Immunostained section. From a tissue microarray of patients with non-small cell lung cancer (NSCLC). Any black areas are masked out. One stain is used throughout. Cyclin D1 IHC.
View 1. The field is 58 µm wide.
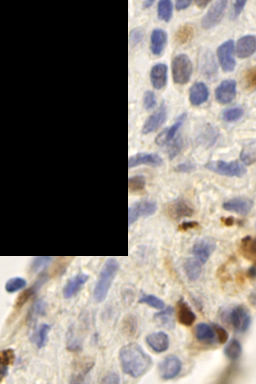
Predominantly alveoli.
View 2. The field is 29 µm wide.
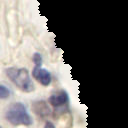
Predominantly alveoli.
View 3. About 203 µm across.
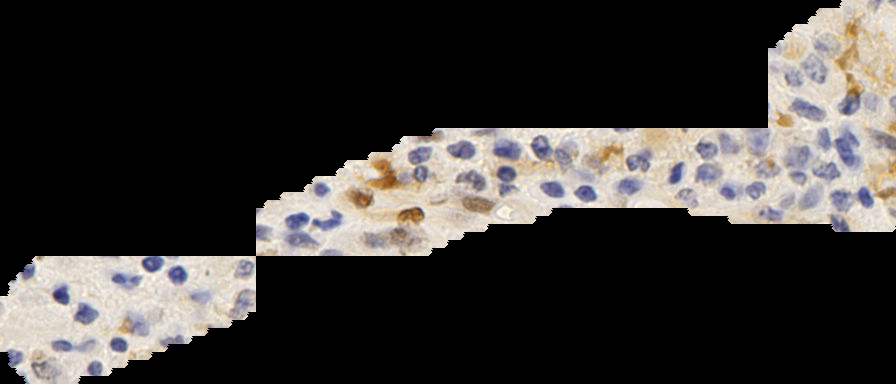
This field shows immune cells.